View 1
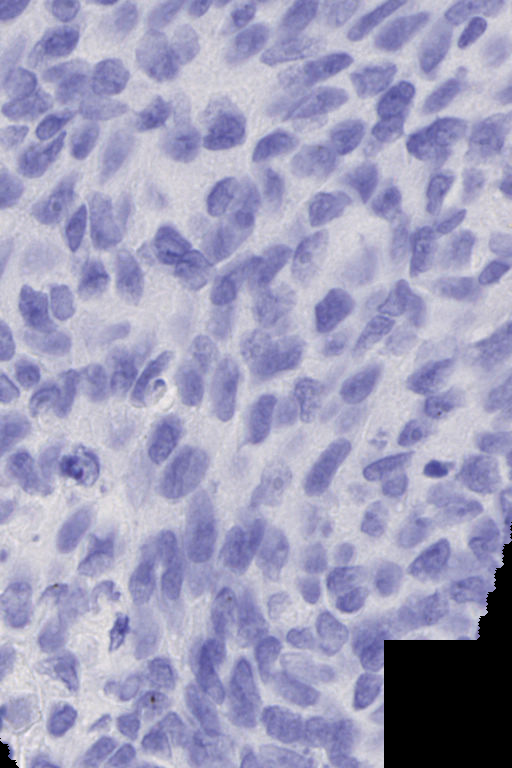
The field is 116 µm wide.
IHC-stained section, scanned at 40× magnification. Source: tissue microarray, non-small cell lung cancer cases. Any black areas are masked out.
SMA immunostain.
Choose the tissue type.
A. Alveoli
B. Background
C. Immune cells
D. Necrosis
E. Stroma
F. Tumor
F. Tumor
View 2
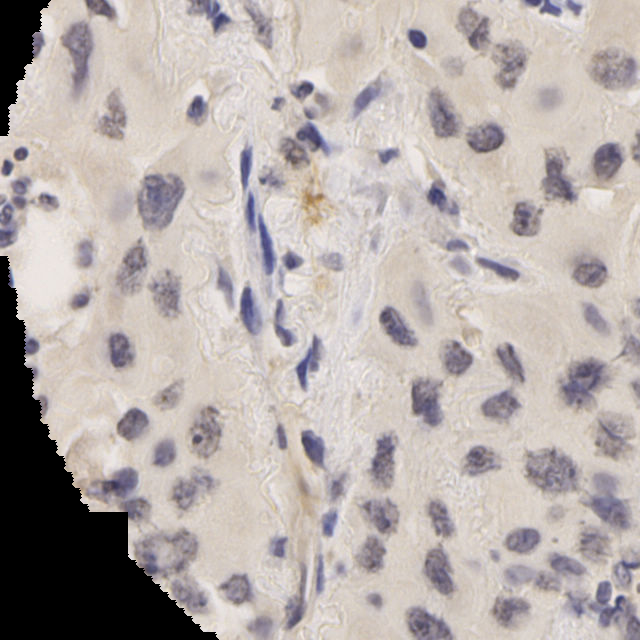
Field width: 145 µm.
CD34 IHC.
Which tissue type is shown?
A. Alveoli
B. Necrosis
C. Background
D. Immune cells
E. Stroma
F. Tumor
F. Tumor